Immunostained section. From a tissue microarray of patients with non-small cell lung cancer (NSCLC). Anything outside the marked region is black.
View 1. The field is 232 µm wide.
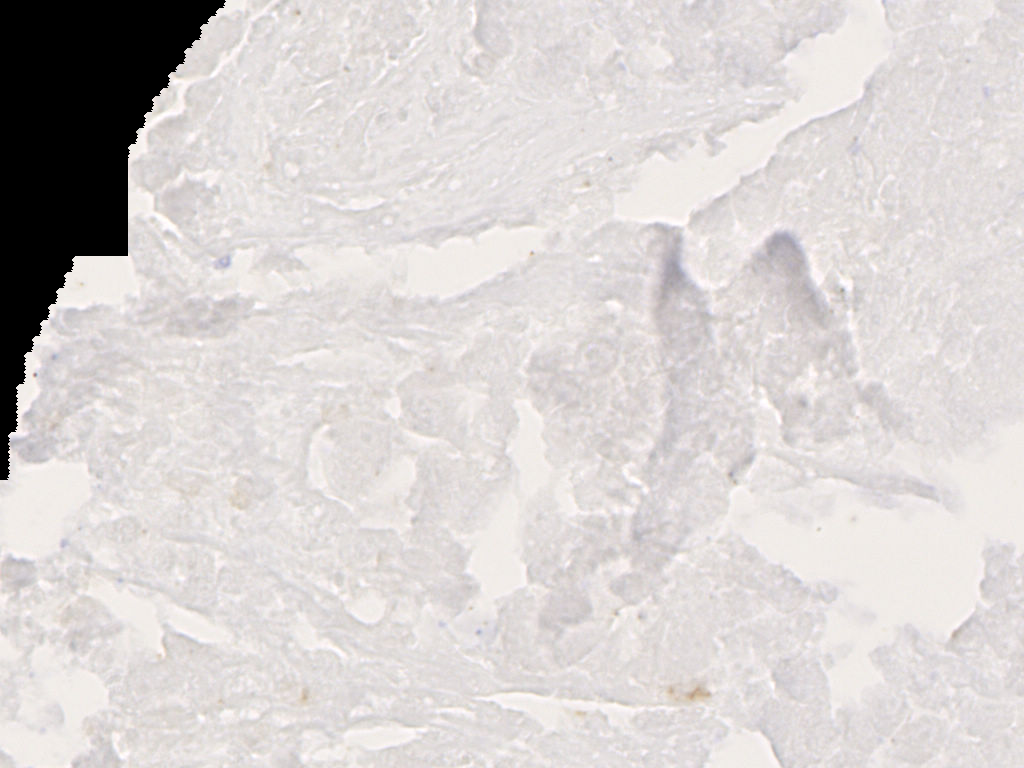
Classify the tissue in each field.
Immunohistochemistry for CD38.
Necrosis.
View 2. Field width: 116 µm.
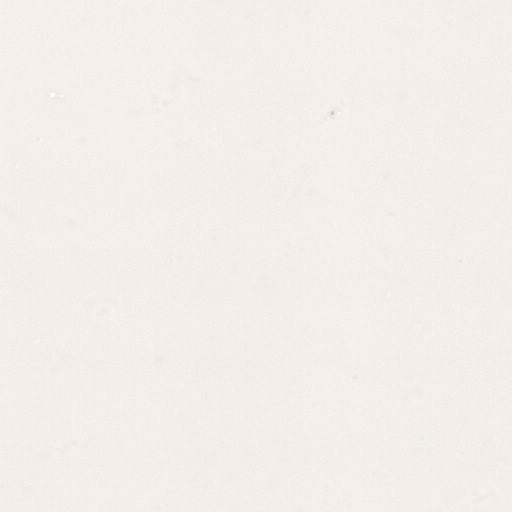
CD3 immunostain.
Background.